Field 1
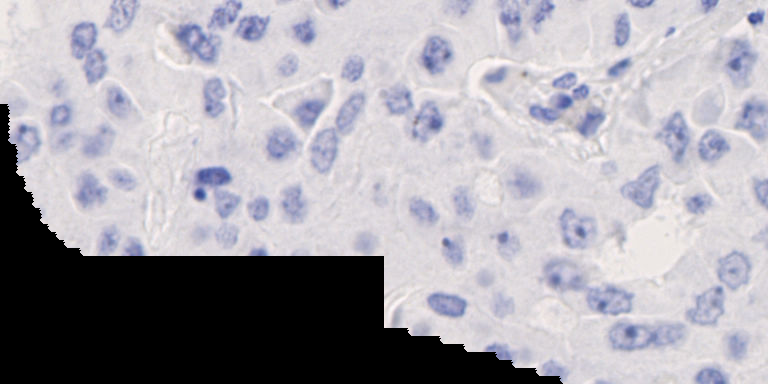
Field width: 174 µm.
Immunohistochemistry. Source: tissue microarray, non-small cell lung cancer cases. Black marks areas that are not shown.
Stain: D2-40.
Tissue type: tumor cells.
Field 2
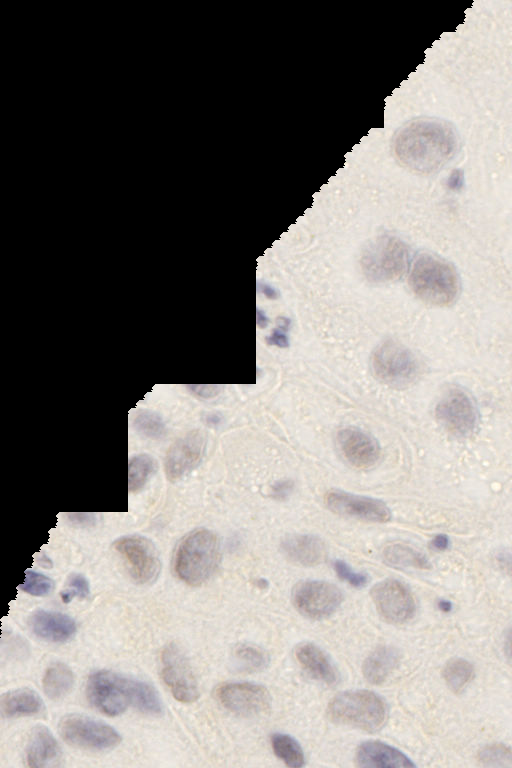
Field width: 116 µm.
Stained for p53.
The field consists mainly of tumor cells.